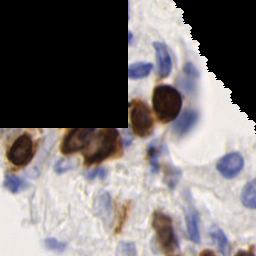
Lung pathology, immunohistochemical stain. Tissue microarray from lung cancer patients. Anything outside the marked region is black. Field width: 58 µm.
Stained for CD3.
{"tissue": "alveoli"}